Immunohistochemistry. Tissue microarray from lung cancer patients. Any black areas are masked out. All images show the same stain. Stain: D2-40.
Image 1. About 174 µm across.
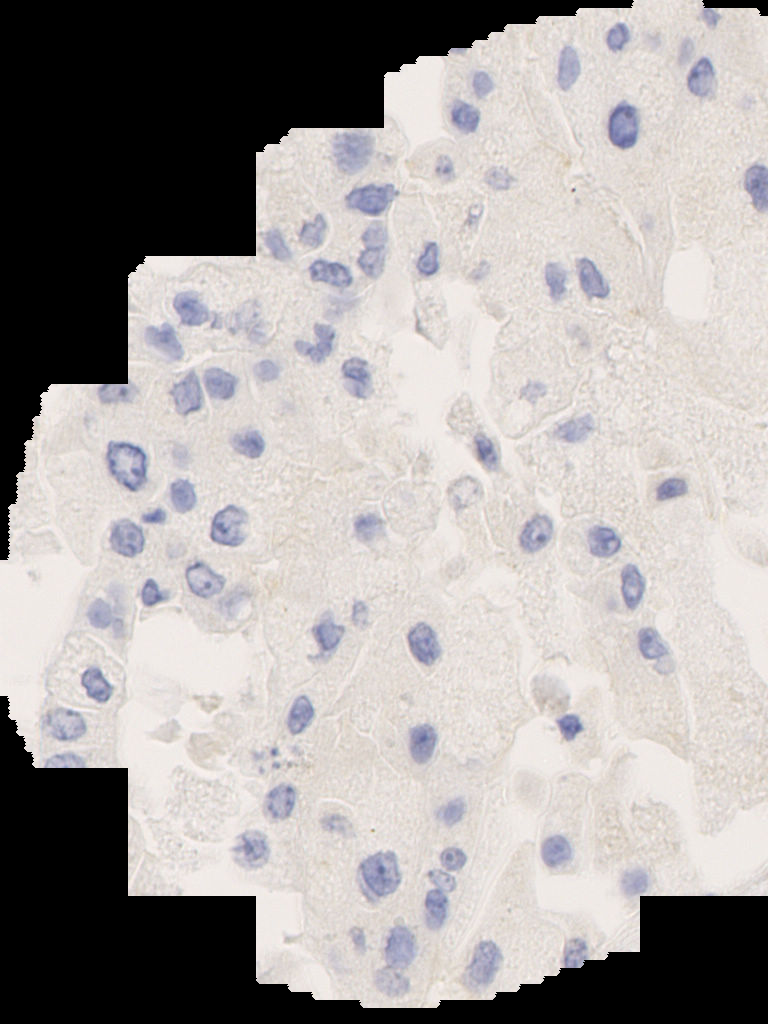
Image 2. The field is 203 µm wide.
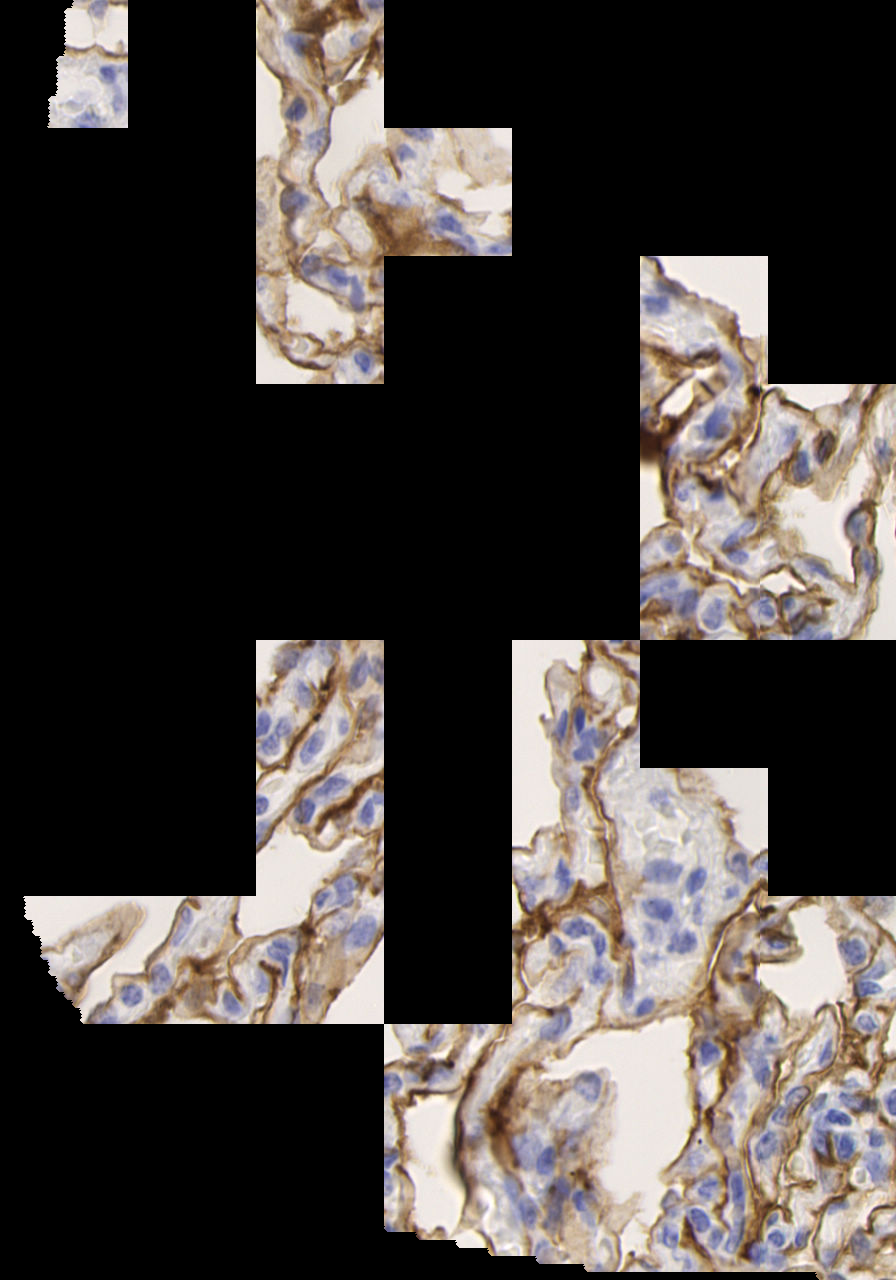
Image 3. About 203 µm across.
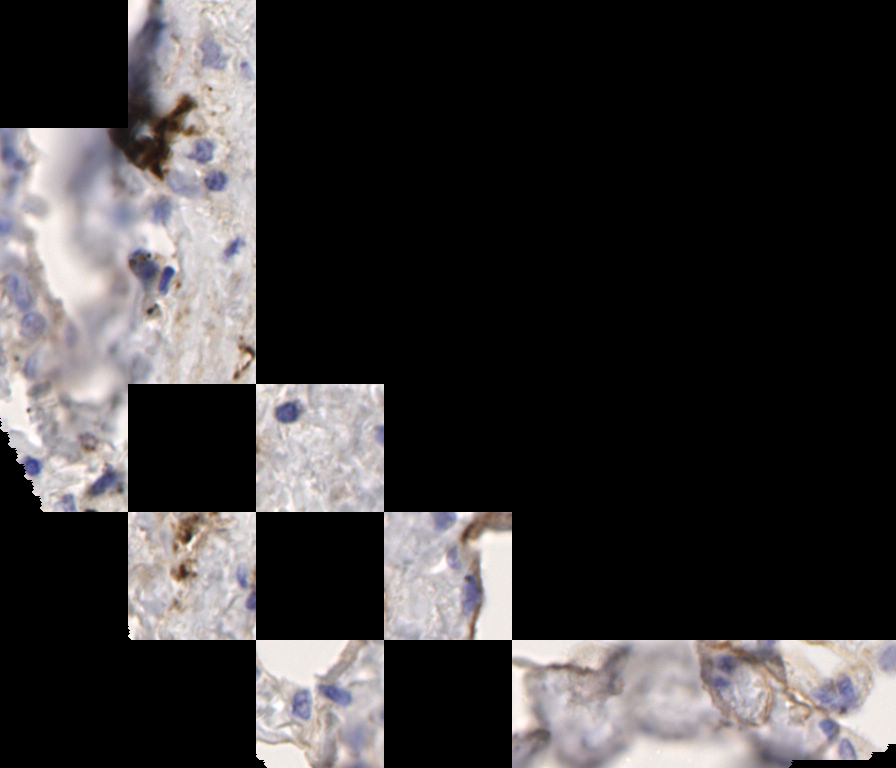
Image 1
The field consists mainly of tumor cells.
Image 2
This field shows alveoli.
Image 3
The region was marked as alveoli.